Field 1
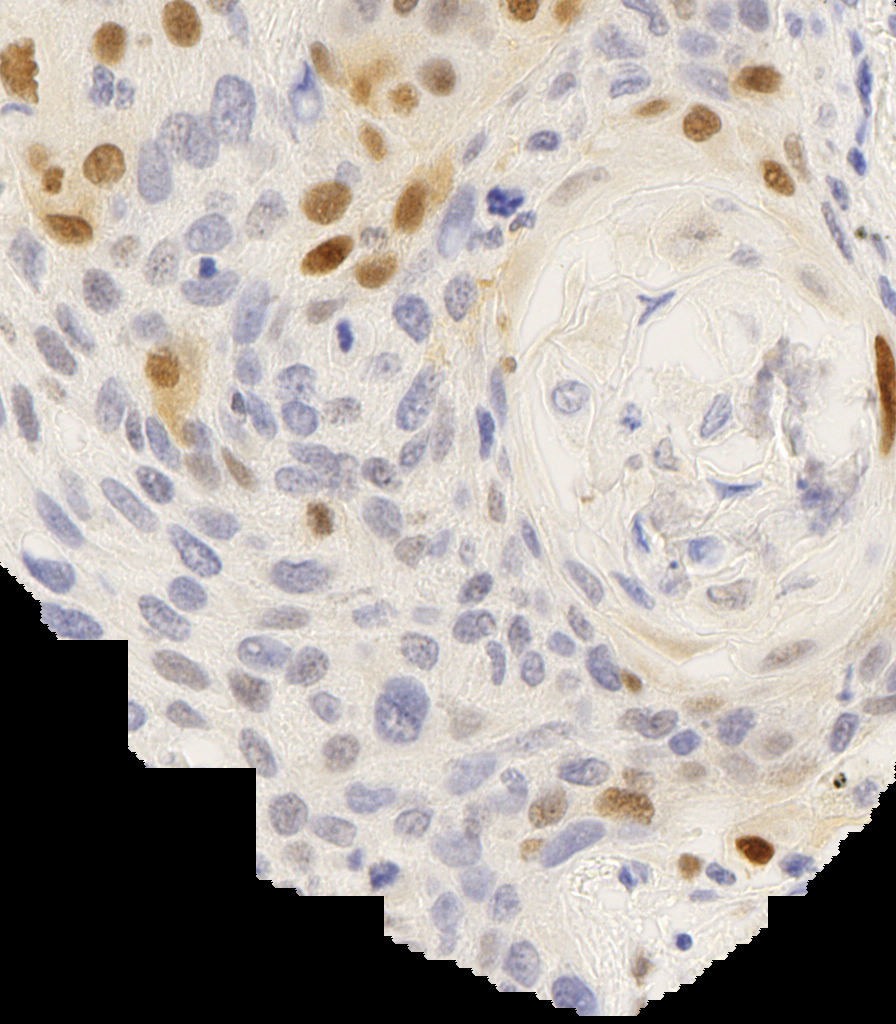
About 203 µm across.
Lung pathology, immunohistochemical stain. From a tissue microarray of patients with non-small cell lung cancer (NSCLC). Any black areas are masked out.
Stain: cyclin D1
Tissue: tumor
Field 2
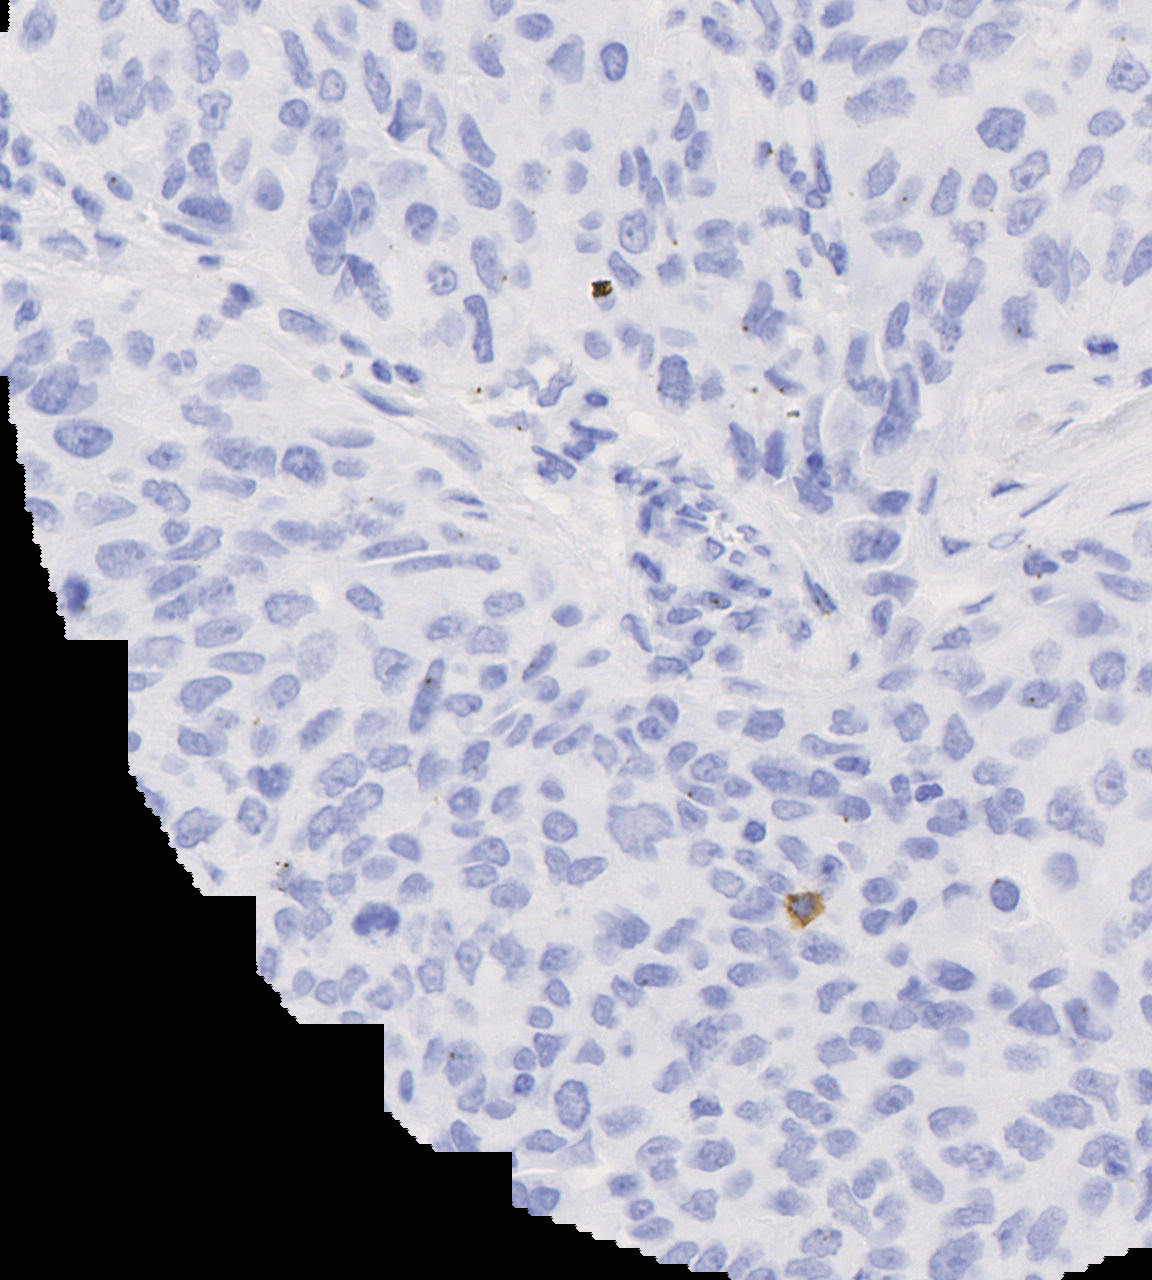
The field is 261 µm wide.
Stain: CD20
Tissue: tumor